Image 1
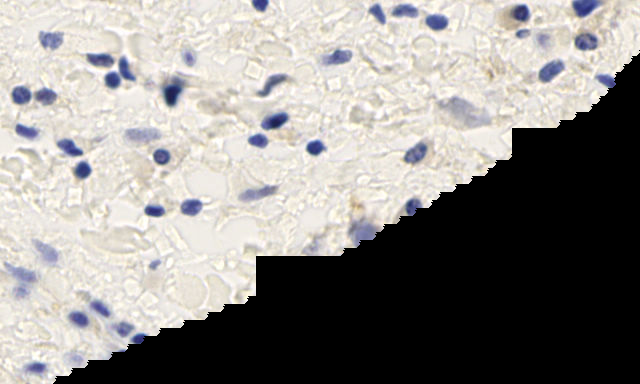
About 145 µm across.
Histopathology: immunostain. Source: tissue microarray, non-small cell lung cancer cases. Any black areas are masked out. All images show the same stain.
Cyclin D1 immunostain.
Stroma.
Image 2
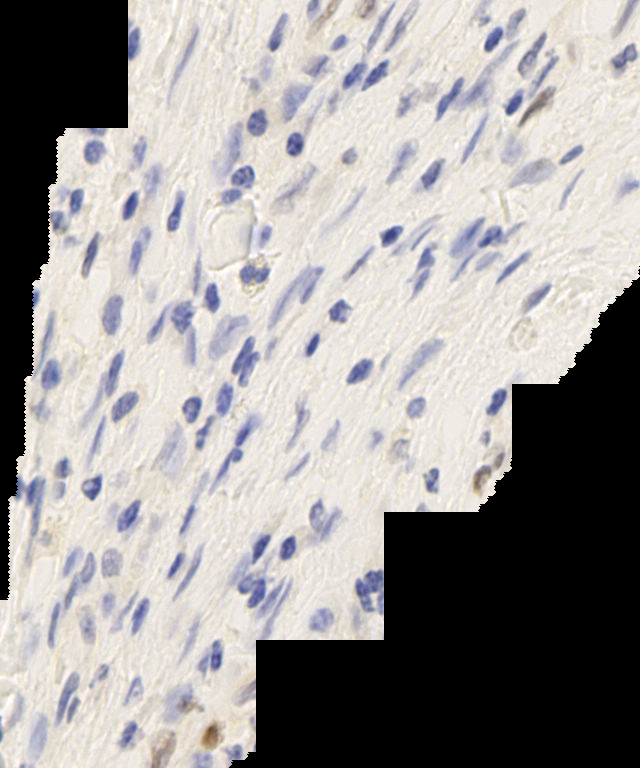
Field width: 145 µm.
This field shows stroma.